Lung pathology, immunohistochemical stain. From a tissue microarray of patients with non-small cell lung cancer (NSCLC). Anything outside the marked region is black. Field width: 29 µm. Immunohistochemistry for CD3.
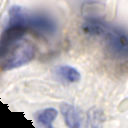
Tissue: alveoli